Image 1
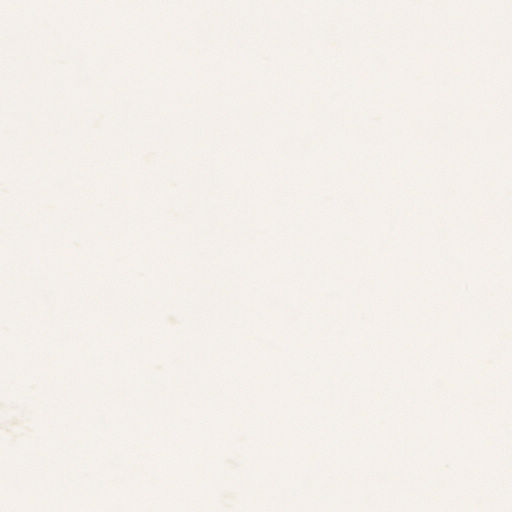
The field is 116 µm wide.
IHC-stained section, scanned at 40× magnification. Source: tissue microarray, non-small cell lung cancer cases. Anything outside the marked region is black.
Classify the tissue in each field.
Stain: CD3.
Background.
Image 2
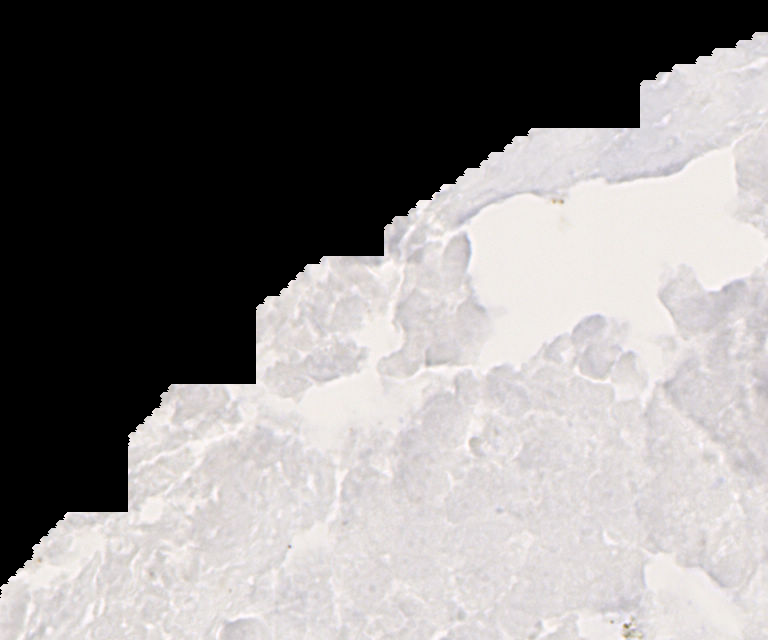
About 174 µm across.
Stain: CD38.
Necrosis.